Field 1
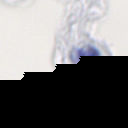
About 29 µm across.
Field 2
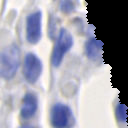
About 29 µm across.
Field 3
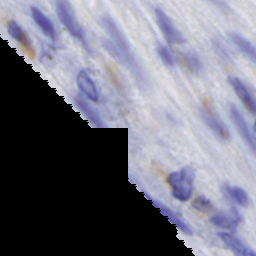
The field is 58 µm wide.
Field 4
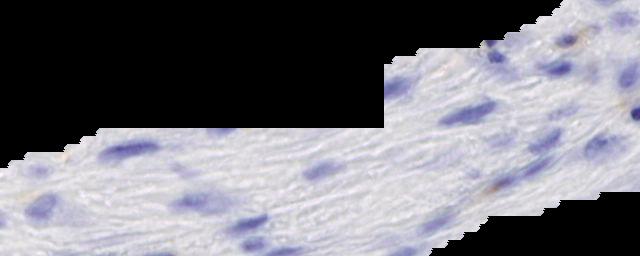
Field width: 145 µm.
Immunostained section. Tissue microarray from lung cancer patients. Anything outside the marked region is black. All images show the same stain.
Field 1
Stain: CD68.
Alveoli.
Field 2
Predominantly alveoli.
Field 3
Stromal tissue.
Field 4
The field consists mainly of stromal tissue.